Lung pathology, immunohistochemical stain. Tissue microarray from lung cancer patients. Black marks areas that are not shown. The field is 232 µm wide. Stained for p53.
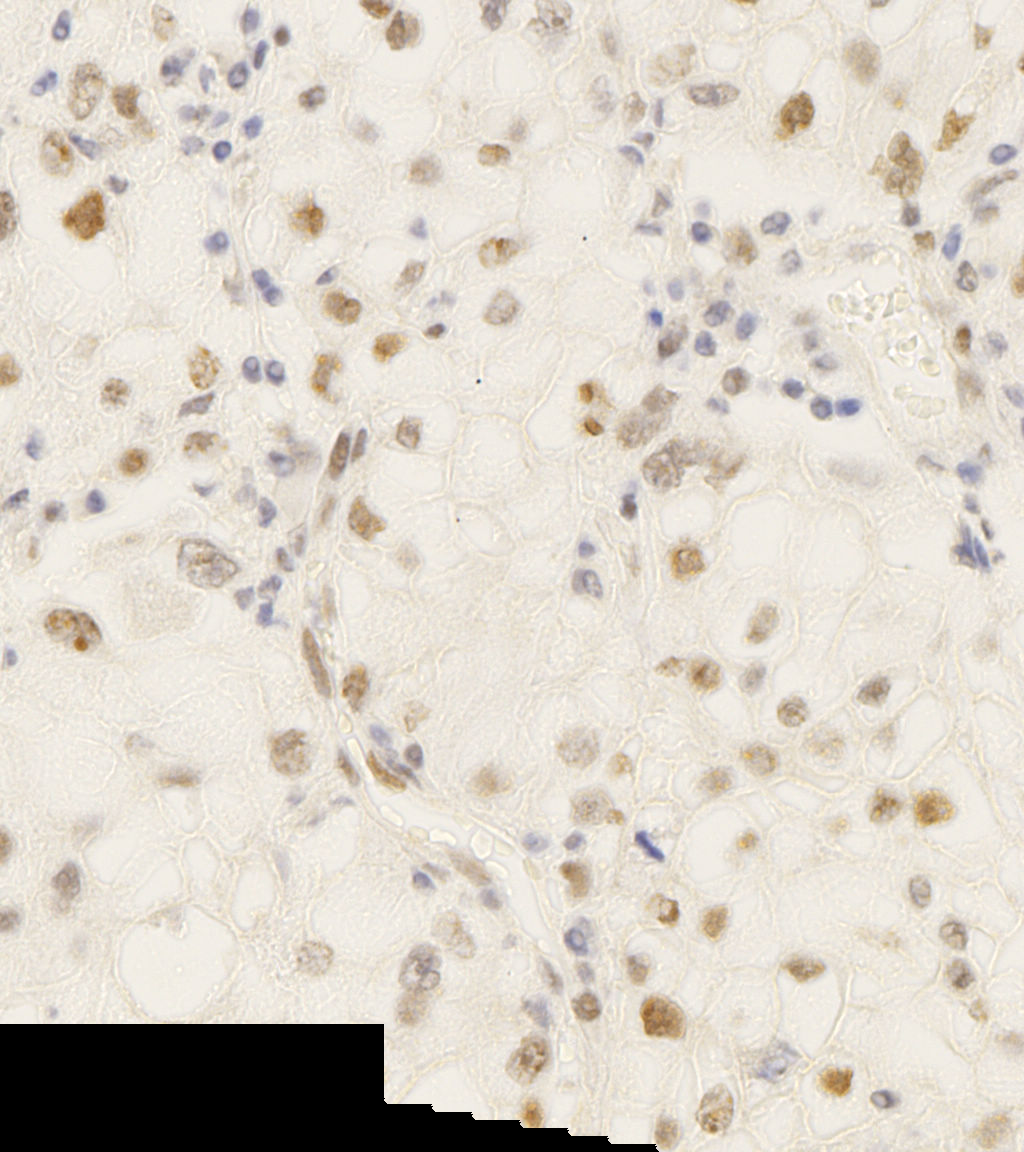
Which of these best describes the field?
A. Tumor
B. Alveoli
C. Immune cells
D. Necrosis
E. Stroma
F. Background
A. Tumor